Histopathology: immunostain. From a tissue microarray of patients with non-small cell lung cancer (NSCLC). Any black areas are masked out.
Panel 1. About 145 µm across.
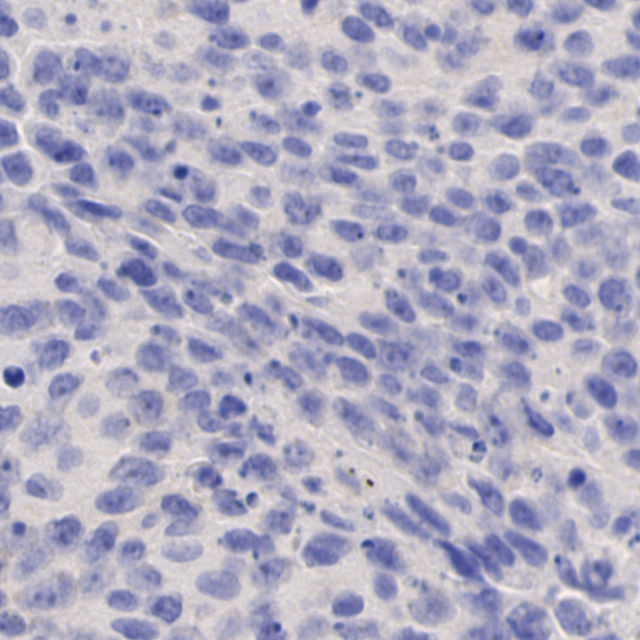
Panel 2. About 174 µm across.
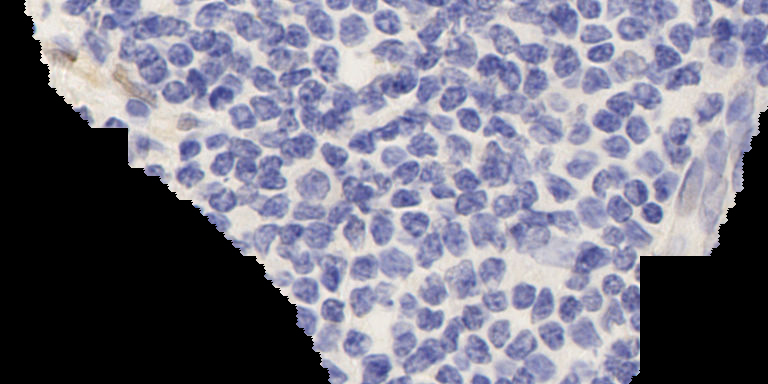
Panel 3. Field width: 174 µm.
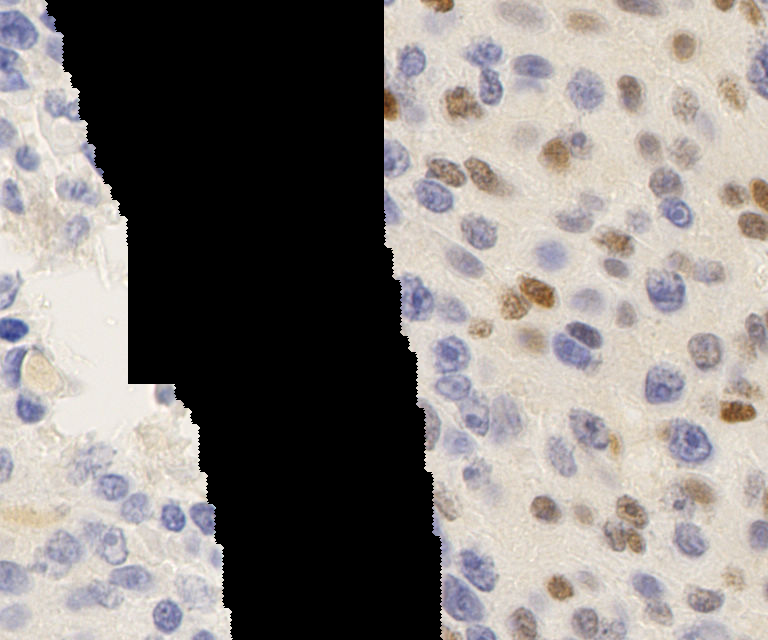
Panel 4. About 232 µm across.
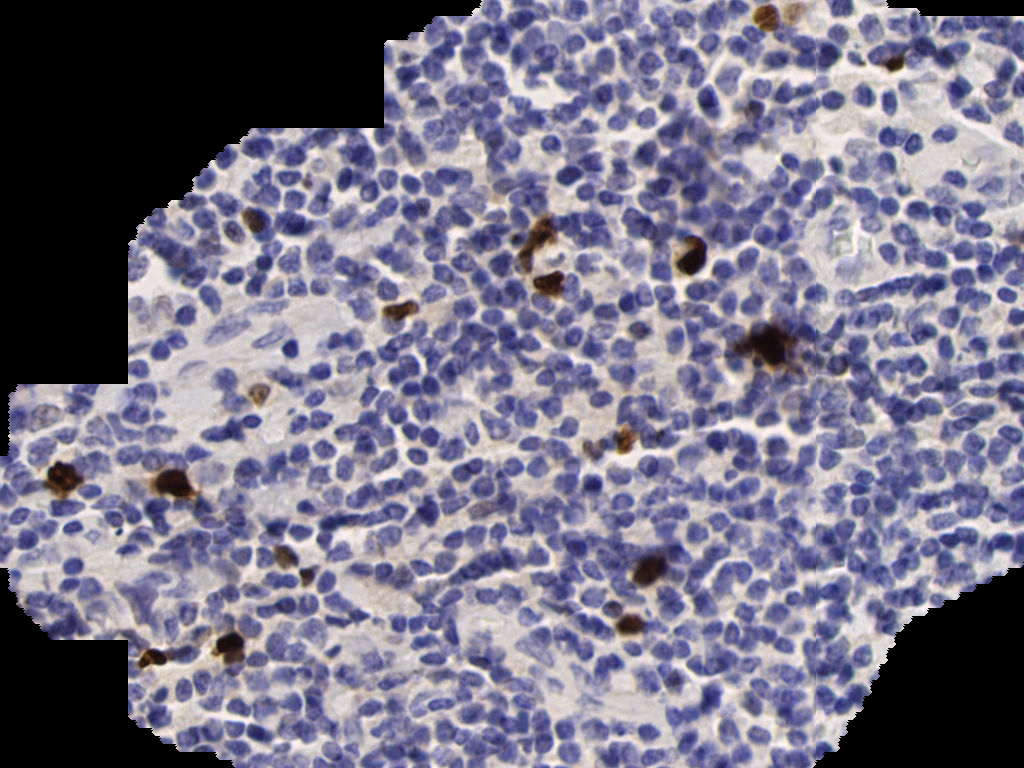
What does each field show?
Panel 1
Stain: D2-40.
Tumor cells.
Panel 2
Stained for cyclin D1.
Immune cells.
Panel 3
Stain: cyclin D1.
Tumor cells.
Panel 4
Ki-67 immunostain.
Immune cells.